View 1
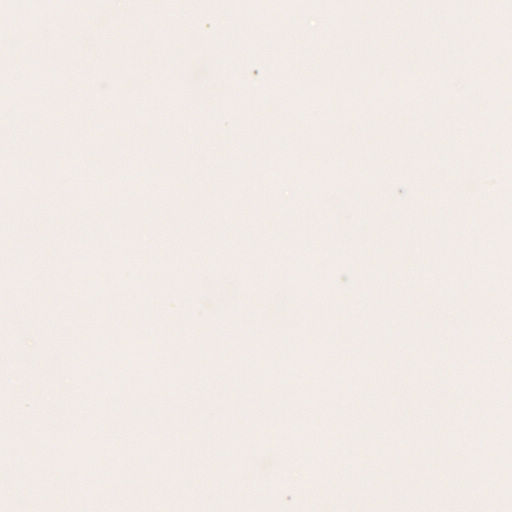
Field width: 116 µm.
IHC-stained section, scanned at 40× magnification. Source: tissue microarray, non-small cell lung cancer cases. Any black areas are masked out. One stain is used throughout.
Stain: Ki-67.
Tissue type: background.
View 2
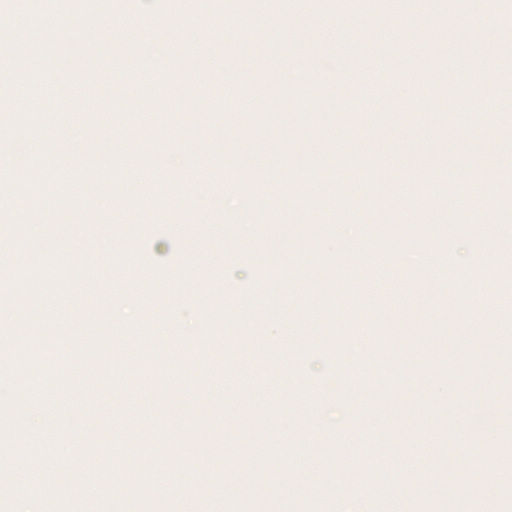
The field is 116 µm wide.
Labeled "background".
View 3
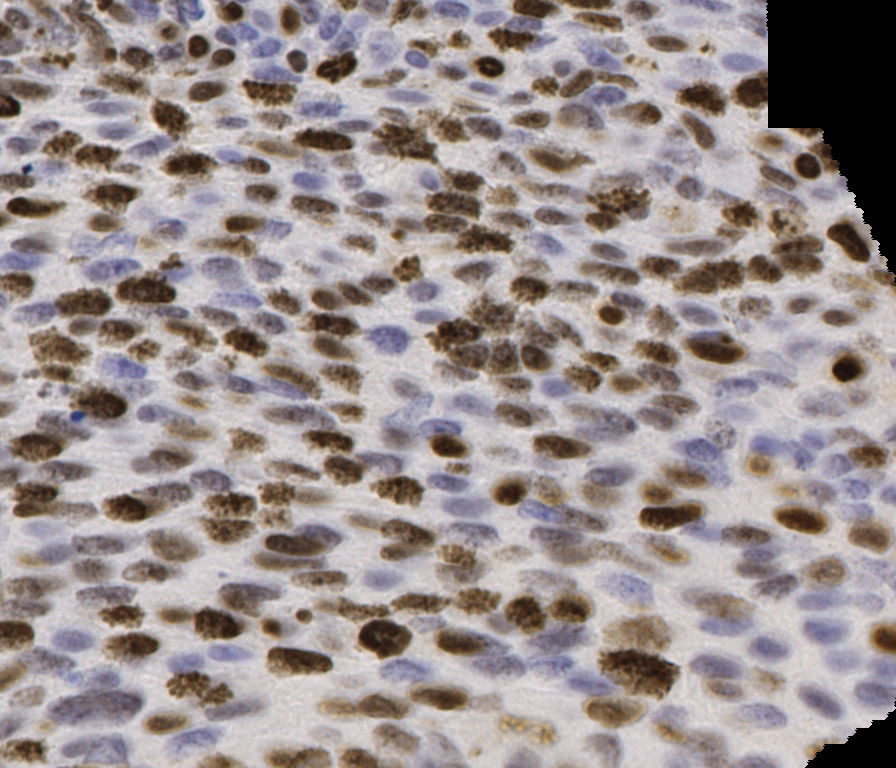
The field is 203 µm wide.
This field shows tumor.
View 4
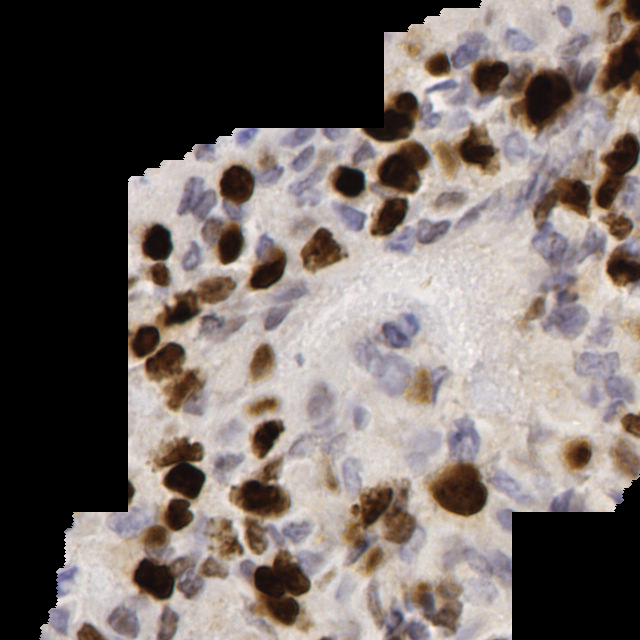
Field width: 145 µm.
The field consists mainly of tumor.